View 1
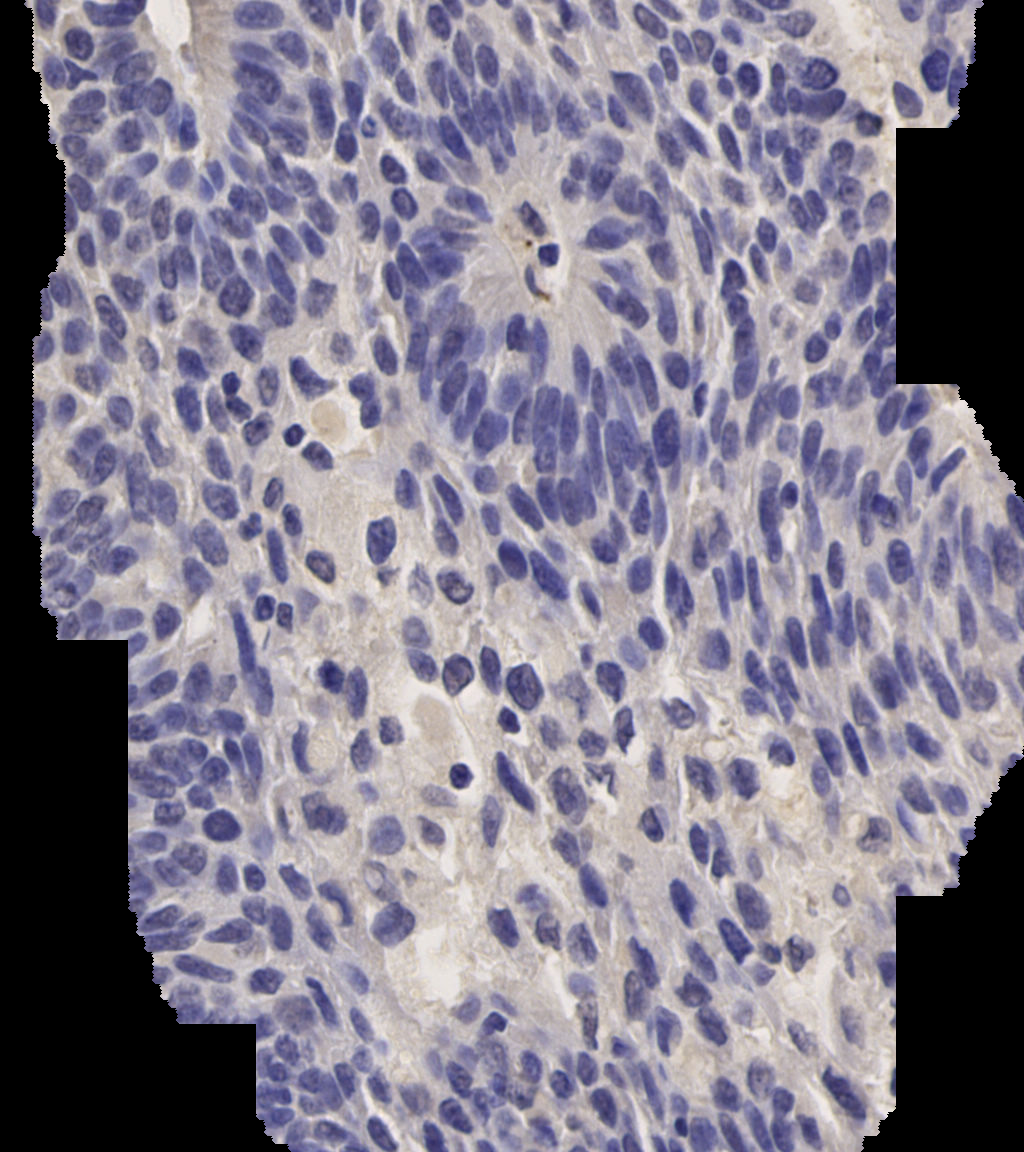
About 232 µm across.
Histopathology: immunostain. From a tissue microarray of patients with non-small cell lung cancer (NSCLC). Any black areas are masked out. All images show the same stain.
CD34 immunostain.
{"tissue": "tumor"}
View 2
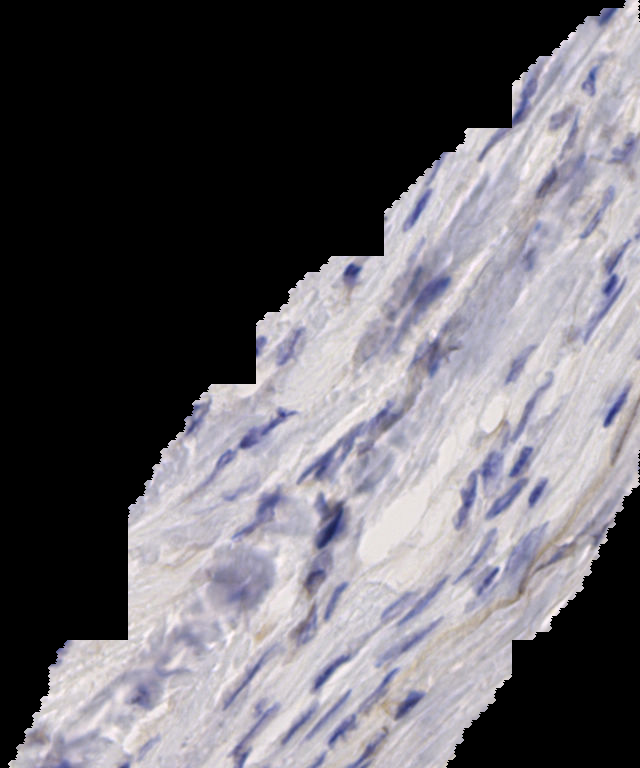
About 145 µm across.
{"tissue": "stroma"}